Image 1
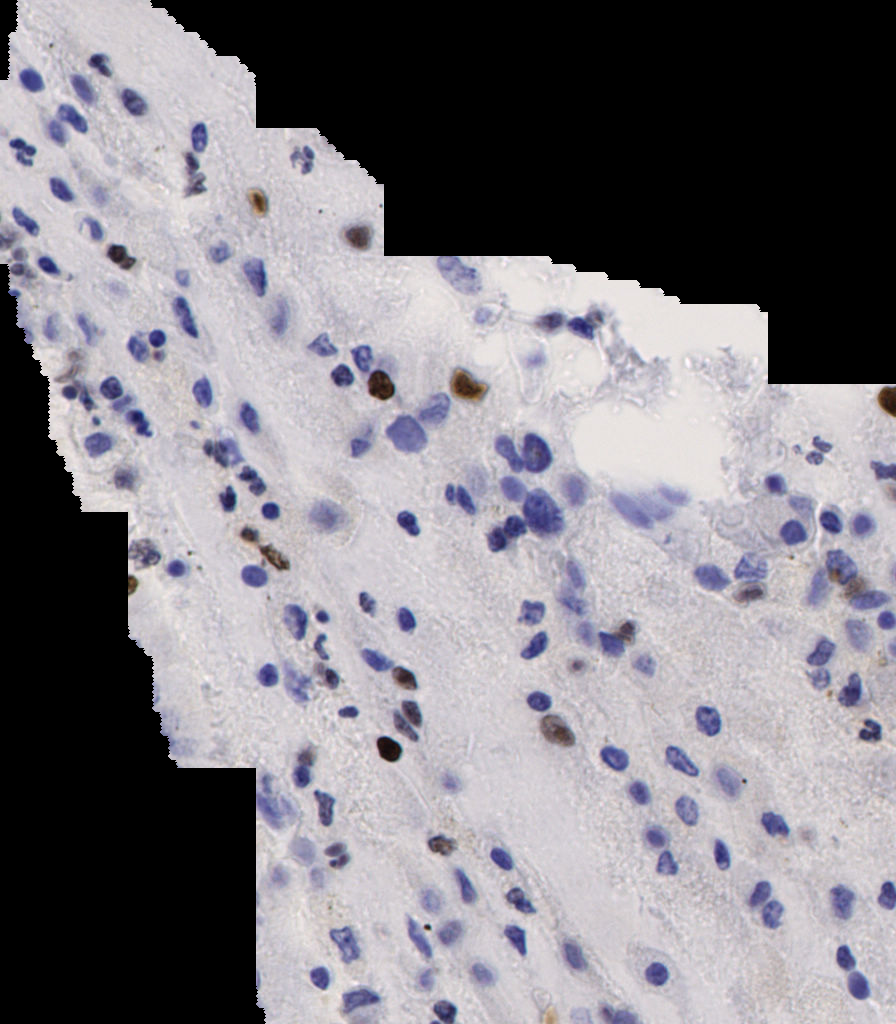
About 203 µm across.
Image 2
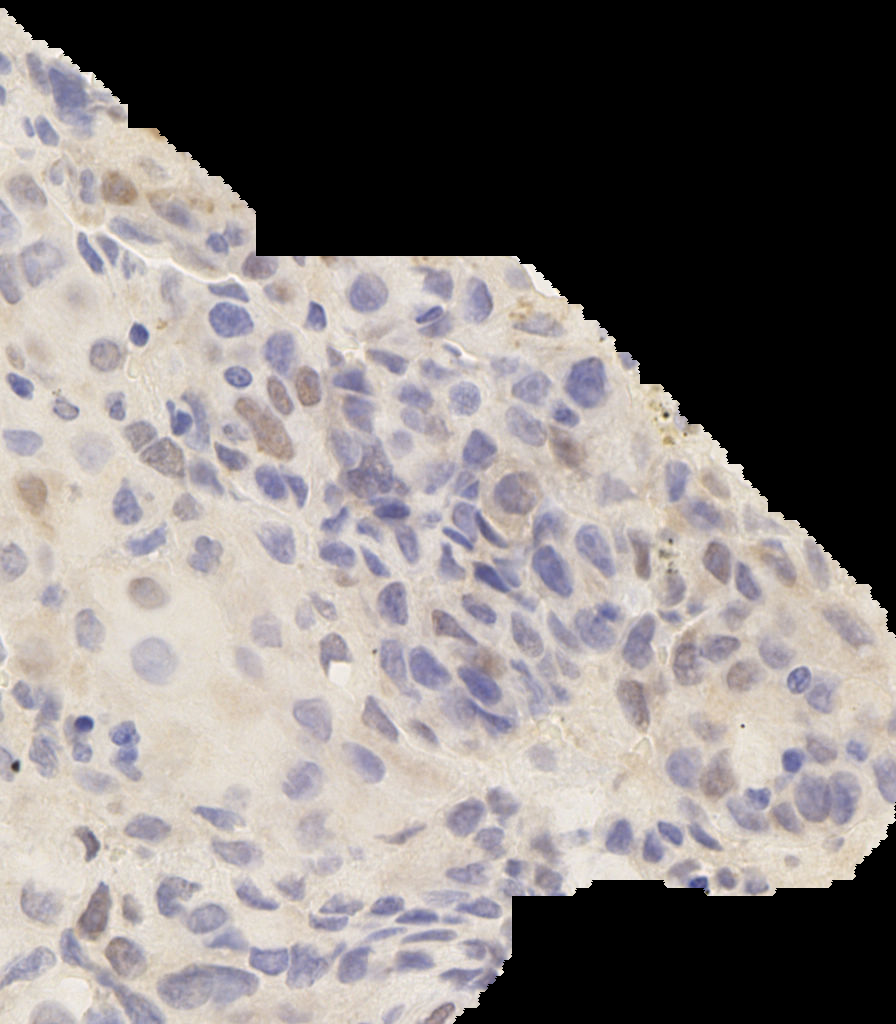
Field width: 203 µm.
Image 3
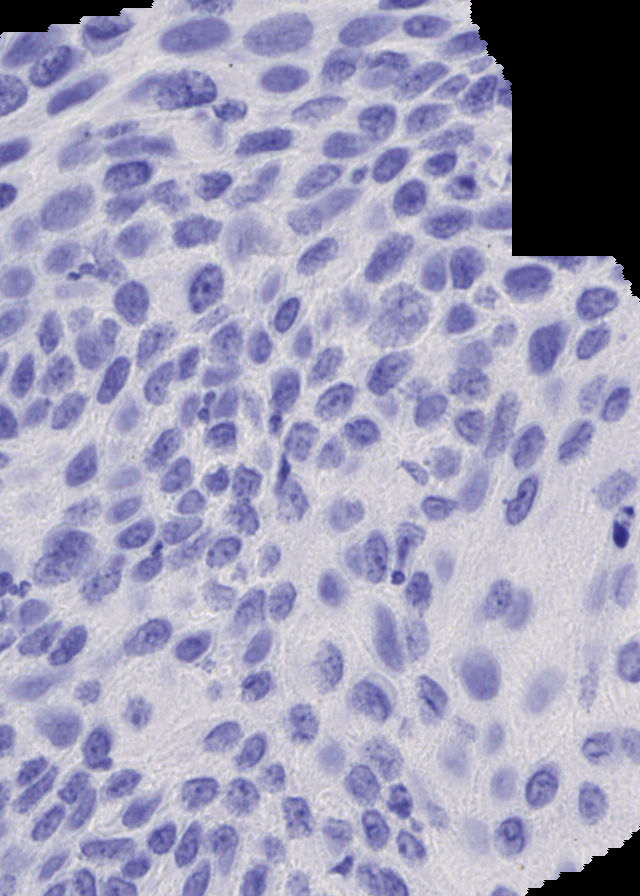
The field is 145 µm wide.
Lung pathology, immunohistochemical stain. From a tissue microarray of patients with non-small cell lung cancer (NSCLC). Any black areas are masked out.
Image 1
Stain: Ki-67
Tissue: stroma
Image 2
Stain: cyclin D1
Tissue: tumor
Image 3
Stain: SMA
Tissue: tumor